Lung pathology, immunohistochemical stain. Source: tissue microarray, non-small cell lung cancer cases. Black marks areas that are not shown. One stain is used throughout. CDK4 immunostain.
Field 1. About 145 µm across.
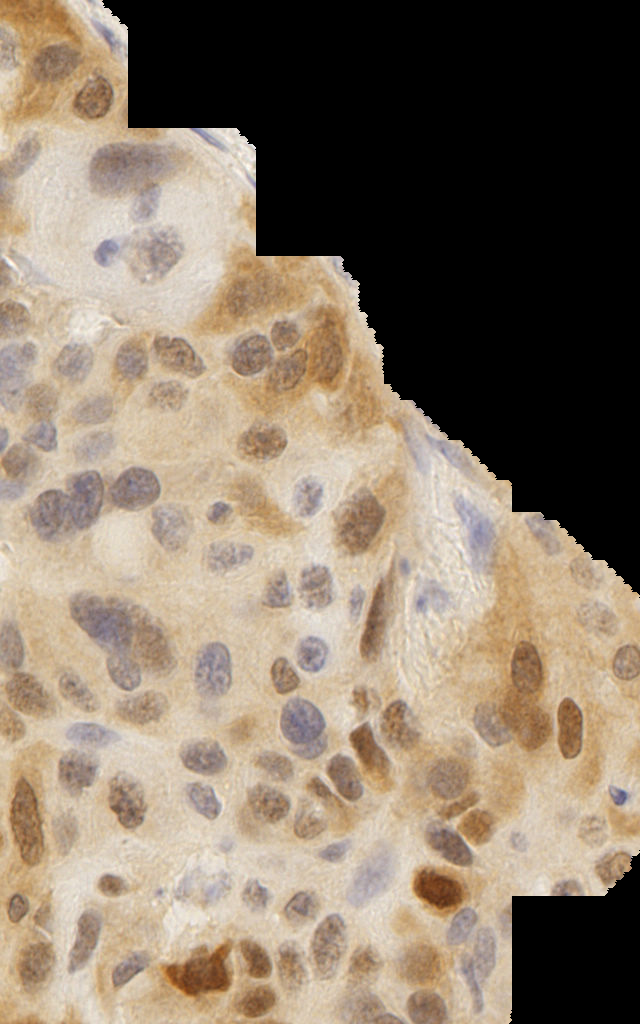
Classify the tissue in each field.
Tumor cells.
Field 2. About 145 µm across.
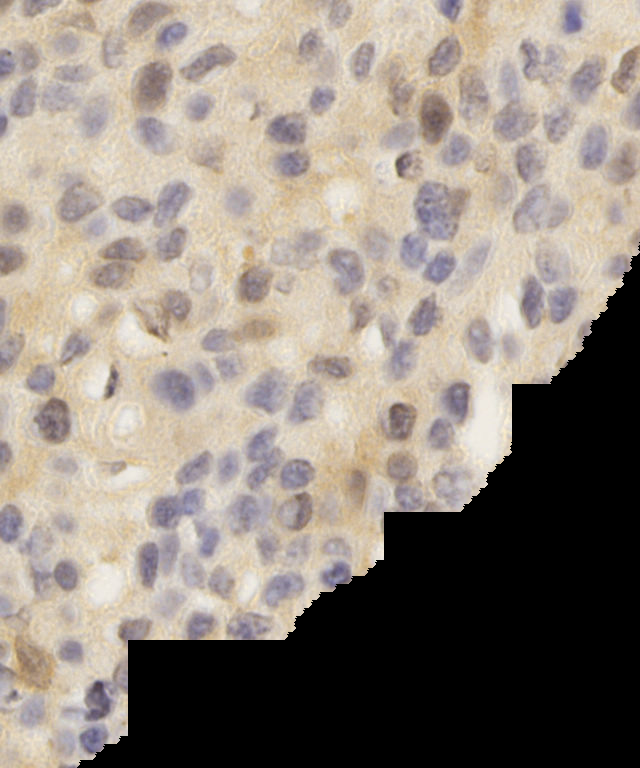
Tumor cells.
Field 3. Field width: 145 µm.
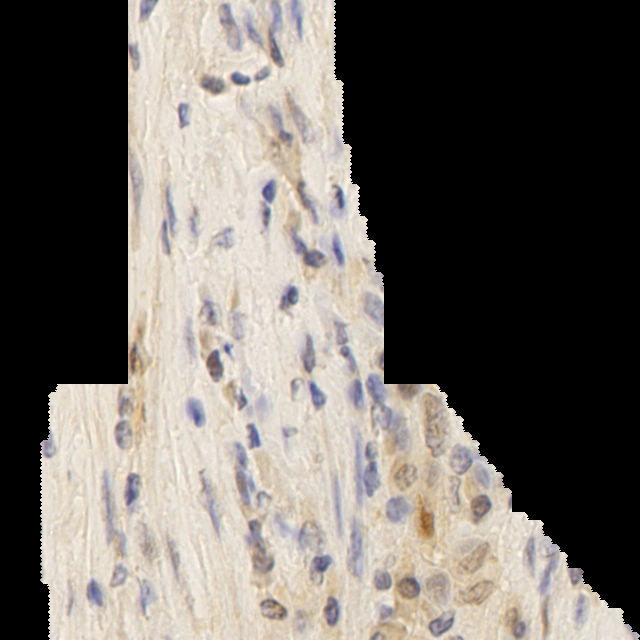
Stroma.